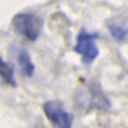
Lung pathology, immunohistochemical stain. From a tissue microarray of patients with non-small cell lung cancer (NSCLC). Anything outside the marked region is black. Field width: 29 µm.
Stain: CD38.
The region was marked as alveoli.